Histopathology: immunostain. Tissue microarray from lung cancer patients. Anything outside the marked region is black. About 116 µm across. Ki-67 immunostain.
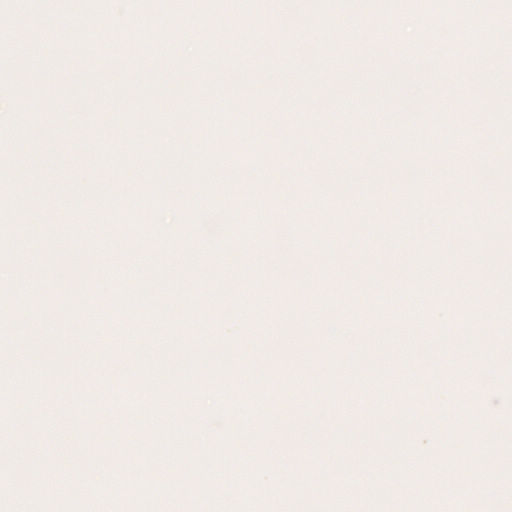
Background.